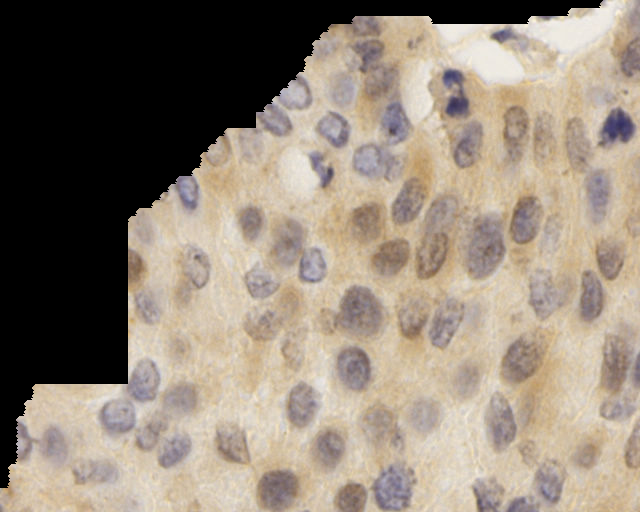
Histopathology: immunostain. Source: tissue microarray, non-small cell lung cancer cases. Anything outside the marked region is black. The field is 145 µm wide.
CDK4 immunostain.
Tissue type: tumor.